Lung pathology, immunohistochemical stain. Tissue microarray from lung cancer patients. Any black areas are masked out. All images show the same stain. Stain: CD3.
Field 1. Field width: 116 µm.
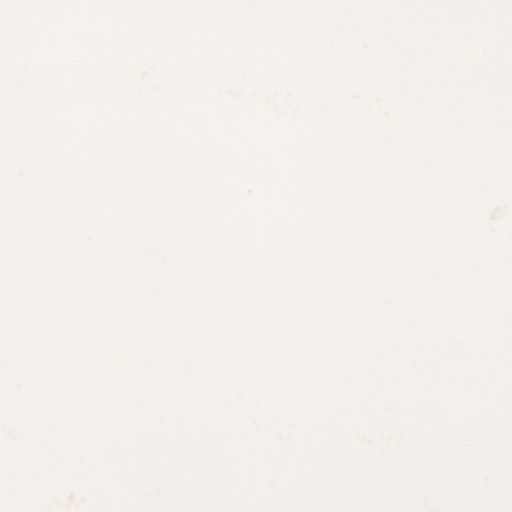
Background.
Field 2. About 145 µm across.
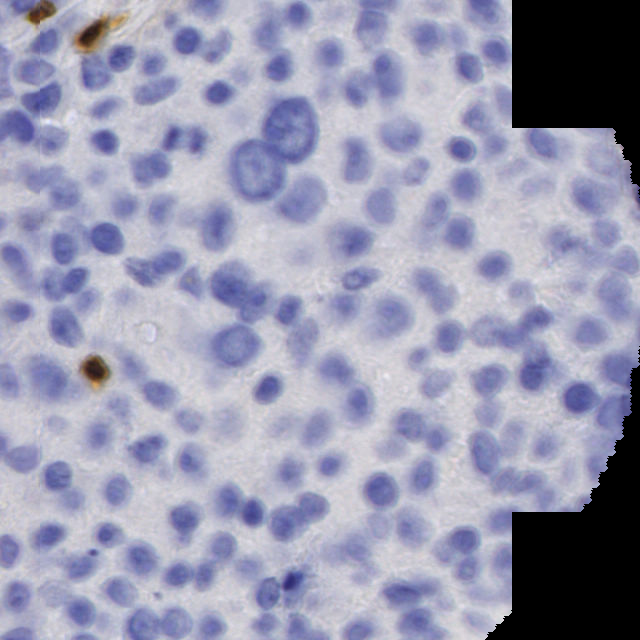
The region was marked as tumor.